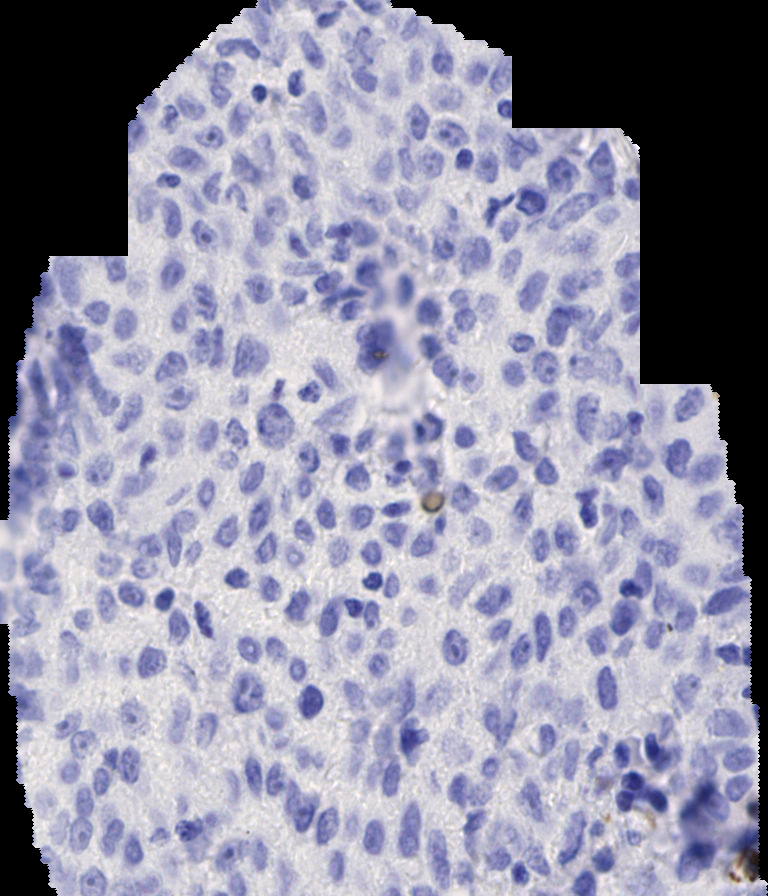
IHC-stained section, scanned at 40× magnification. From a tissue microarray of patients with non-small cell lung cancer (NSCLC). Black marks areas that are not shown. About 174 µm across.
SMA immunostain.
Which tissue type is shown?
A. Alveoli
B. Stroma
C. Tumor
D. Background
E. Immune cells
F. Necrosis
C. Tumor